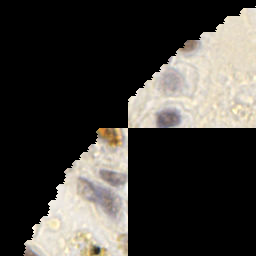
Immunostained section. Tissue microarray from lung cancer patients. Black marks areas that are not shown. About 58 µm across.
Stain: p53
Tissue: alveoli